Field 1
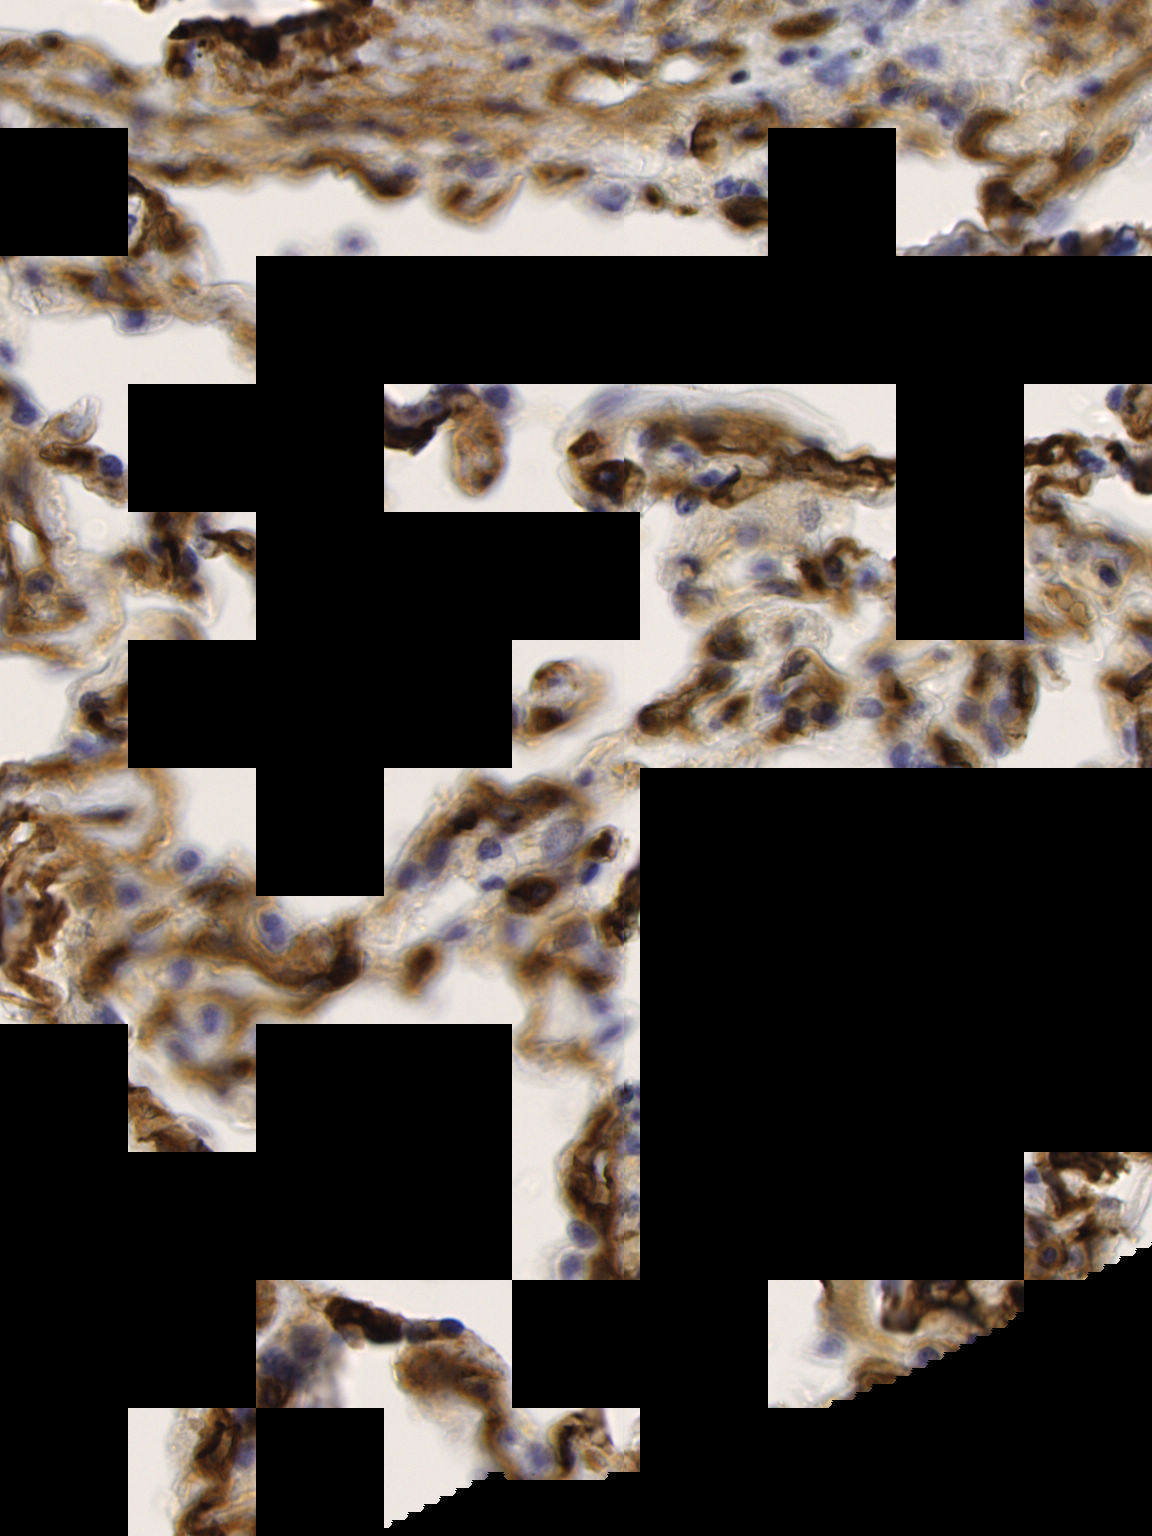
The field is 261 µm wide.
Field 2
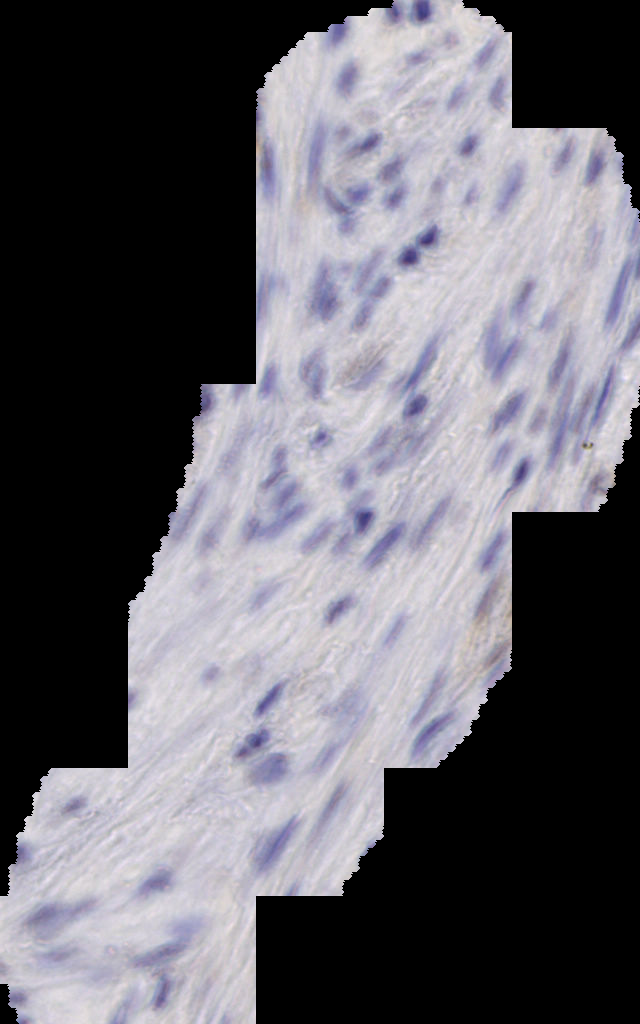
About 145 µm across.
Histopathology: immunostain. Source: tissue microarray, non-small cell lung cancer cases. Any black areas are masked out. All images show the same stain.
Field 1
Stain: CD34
Tissue: alveoli
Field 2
Tissue: stroma